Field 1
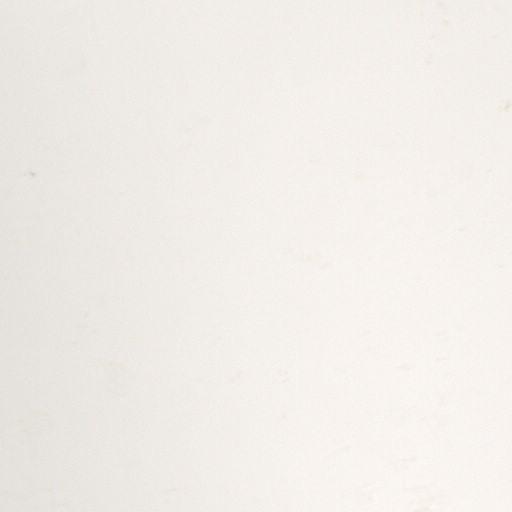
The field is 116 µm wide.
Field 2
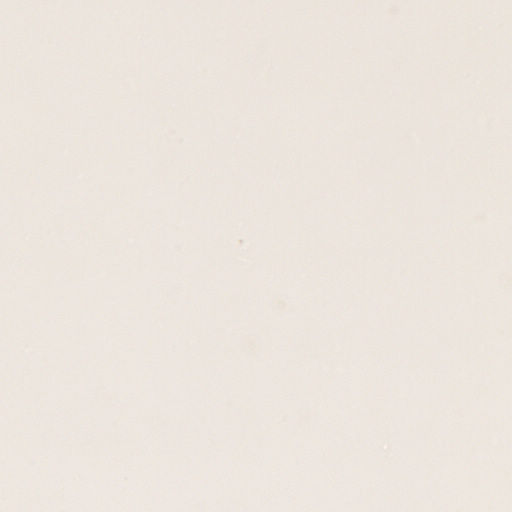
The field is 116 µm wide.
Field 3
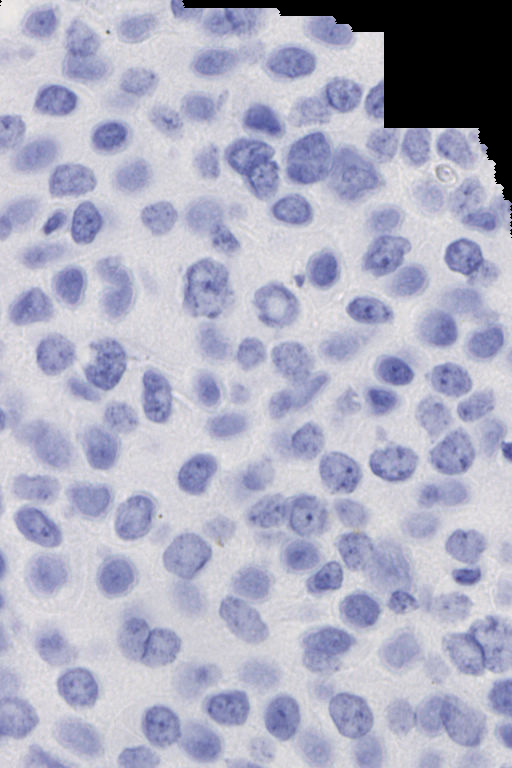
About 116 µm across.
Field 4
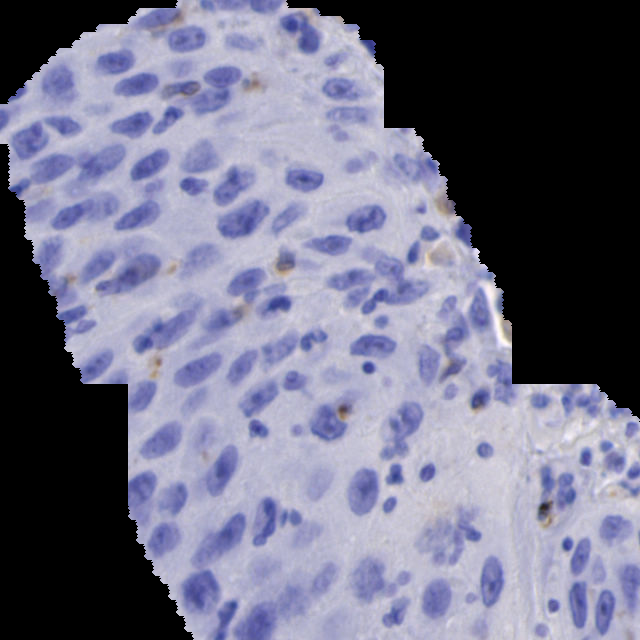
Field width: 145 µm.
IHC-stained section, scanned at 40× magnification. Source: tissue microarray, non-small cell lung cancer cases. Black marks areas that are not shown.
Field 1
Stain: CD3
Tissue: background
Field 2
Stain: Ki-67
Tissue: background
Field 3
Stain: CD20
Tissue: tumor
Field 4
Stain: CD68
Tissue: tumor